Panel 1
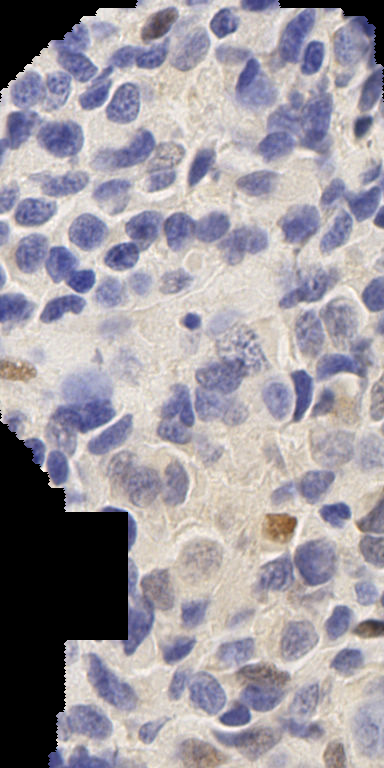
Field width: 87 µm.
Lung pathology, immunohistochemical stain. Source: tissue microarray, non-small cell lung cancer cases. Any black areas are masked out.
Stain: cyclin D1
Tissue: tumor
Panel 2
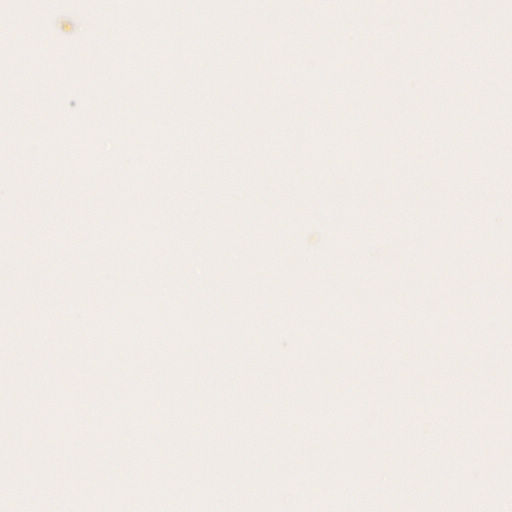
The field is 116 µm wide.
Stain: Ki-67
Tissue: background